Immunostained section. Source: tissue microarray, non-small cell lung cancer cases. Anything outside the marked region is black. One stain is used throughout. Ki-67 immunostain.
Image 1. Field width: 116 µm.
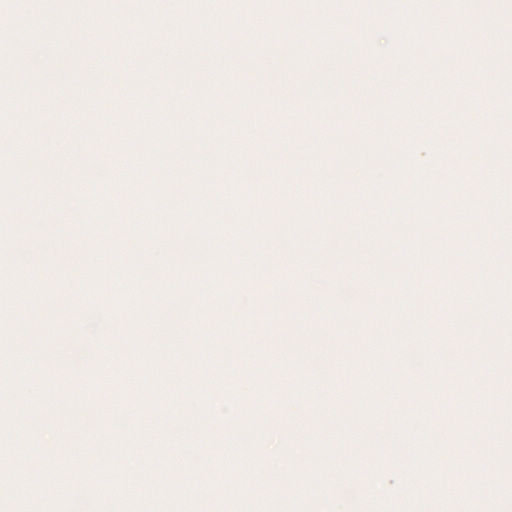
Tissue: background
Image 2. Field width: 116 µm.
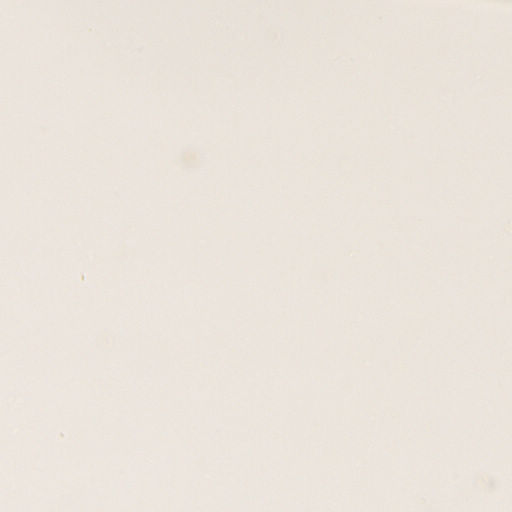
Tissue: background
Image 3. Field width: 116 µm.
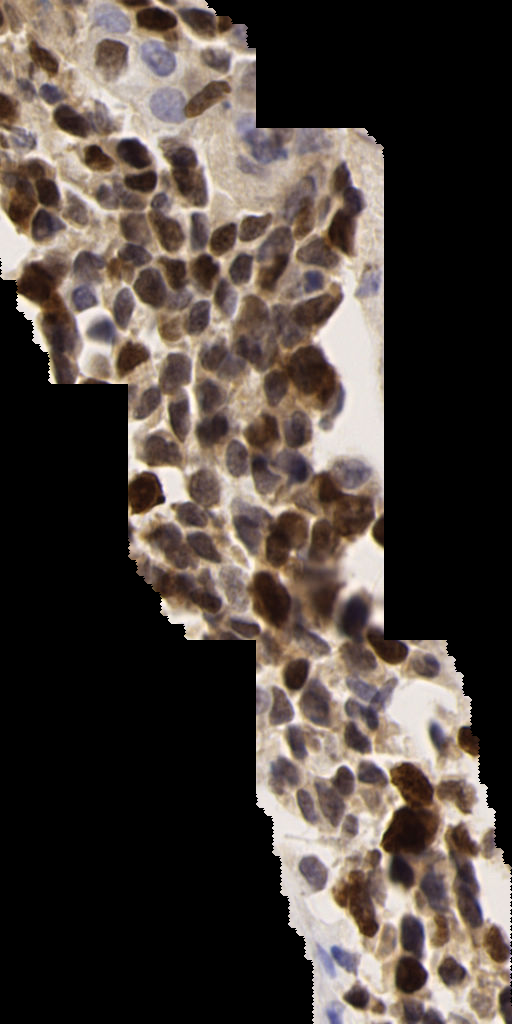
Tissue: tumor
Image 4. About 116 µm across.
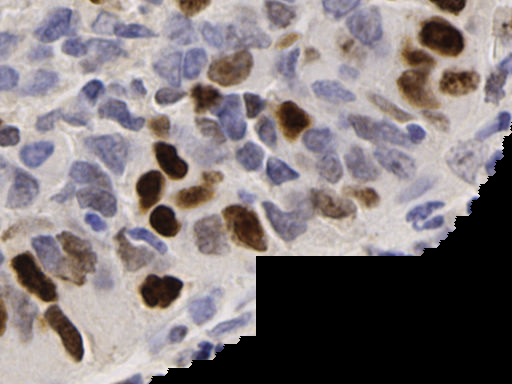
Tissue: tumor
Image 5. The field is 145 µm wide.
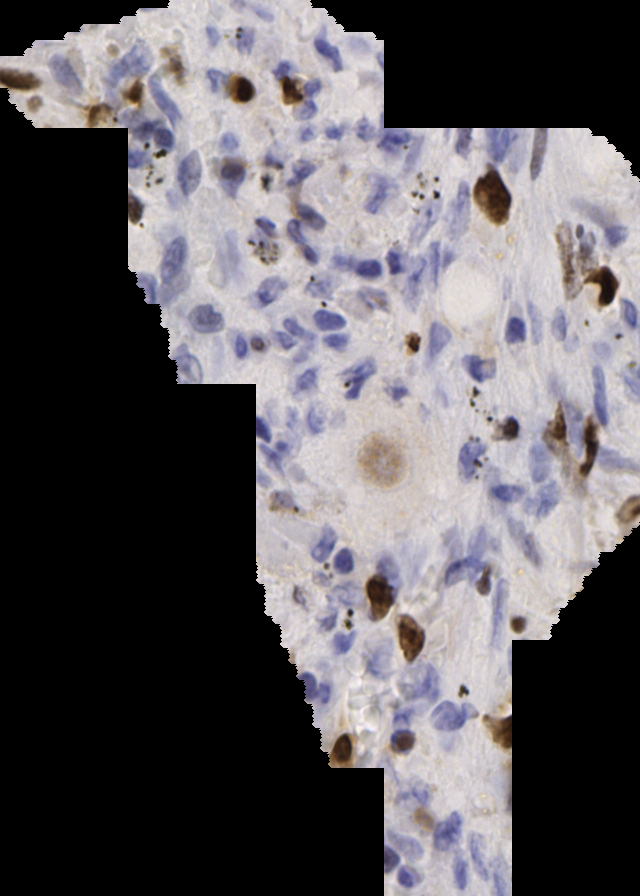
Tissue: stroma
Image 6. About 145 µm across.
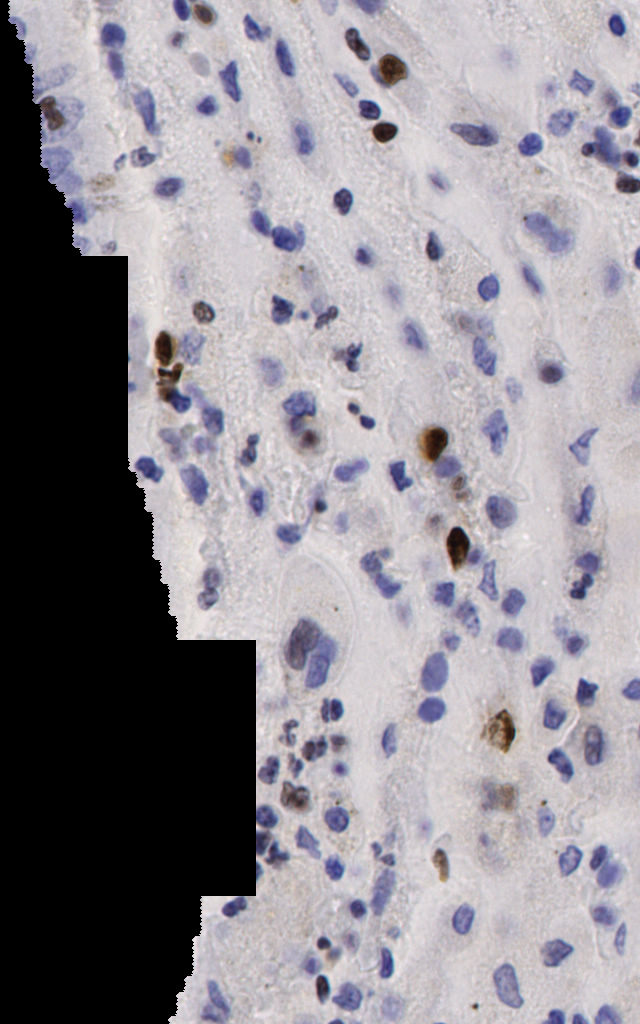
Tissue: stroma